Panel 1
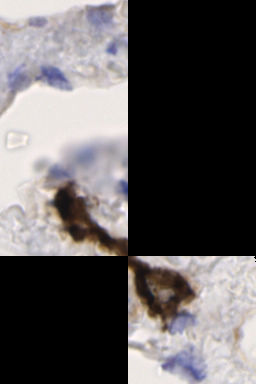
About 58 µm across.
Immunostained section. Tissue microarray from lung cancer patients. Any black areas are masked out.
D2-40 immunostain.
The field consists mainly of alveoli.
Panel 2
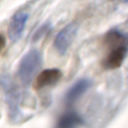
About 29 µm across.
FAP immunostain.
The field consists mainly of alveoli.